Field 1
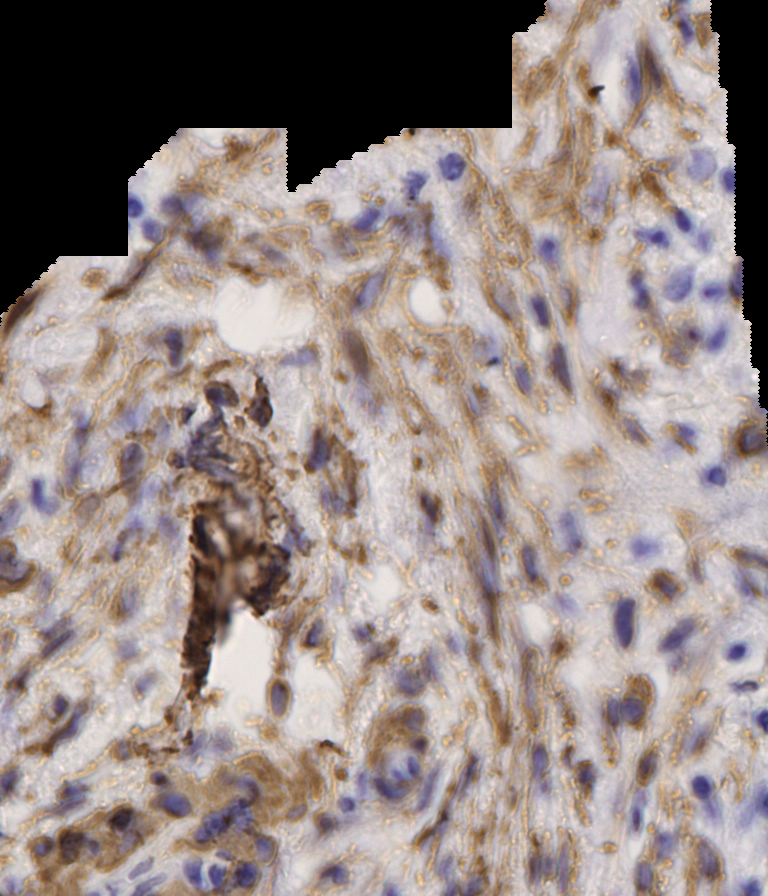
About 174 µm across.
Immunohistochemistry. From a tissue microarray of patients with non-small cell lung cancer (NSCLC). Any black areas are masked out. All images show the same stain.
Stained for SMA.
The region was marked as stromal tissue.
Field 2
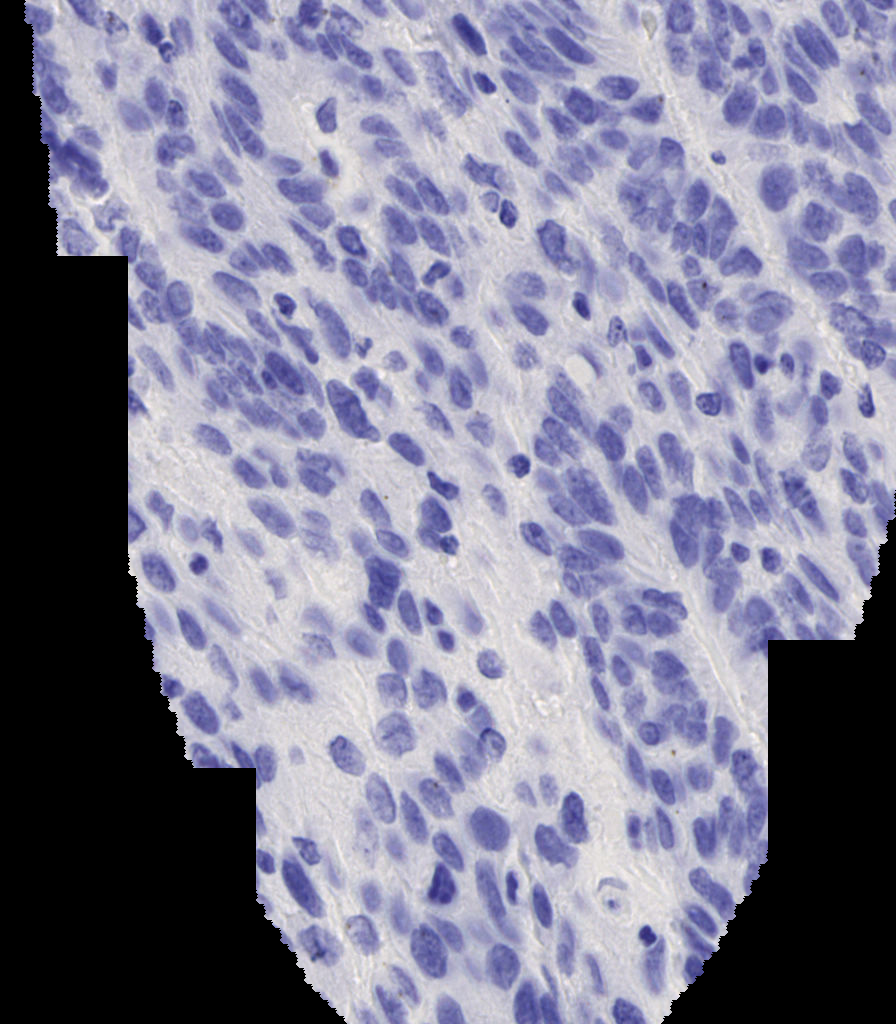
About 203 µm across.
The region was marked as tumor tissue.